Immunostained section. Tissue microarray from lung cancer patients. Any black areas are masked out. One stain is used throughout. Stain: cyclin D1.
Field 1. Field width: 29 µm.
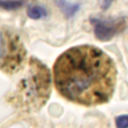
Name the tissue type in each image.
Alveoli.
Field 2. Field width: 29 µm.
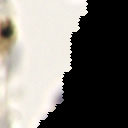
Alveoli.
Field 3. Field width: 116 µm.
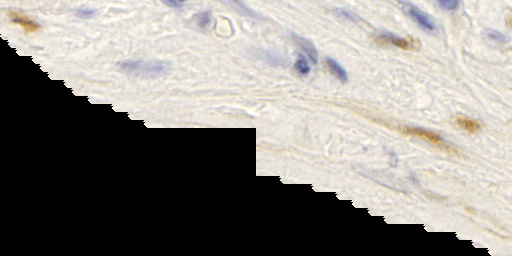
Stroma.